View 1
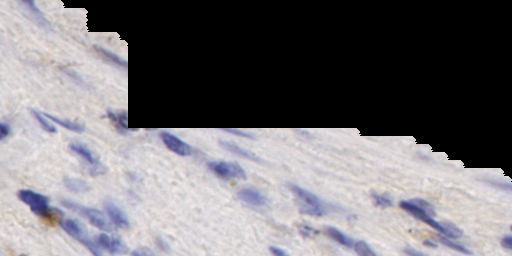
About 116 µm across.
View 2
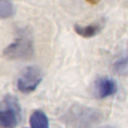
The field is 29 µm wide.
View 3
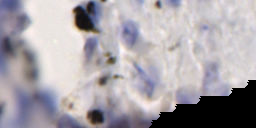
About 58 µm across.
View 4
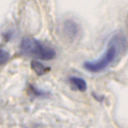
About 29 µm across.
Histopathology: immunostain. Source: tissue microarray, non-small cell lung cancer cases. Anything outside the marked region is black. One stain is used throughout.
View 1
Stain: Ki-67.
Predominantly stroma.
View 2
This field shows alveoli.
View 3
Tissue type: stroma.
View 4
Tissue type: alveoli.